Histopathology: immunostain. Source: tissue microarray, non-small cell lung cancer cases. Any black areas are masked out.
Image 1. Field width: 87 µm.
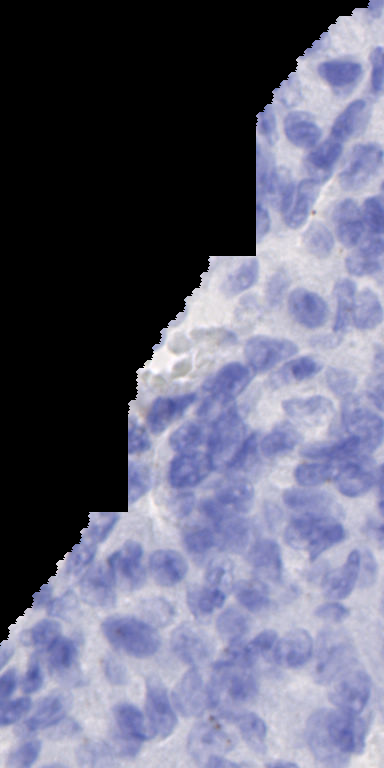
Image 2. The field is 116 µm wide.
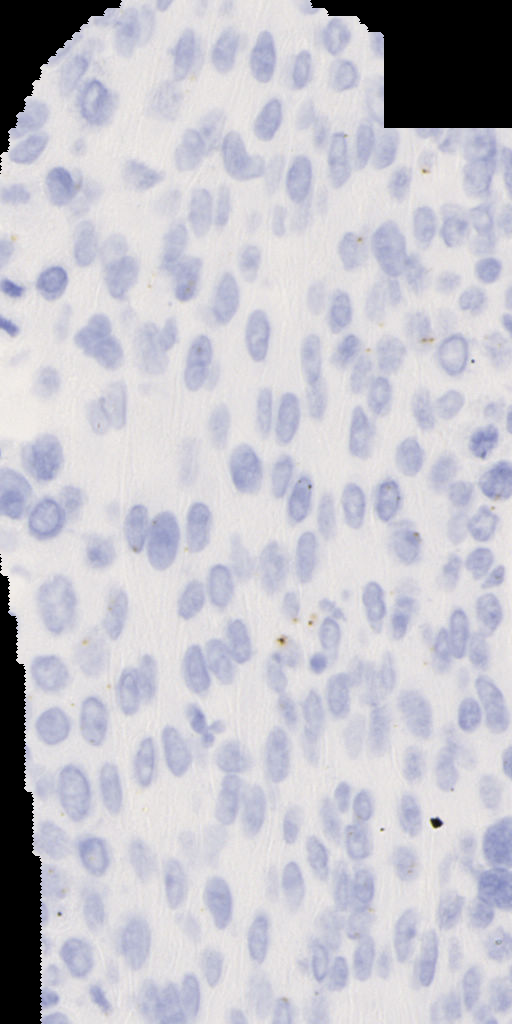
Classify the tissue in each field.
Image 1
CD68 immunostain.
Tumor cells.
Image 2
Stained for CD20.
Tumor cells.